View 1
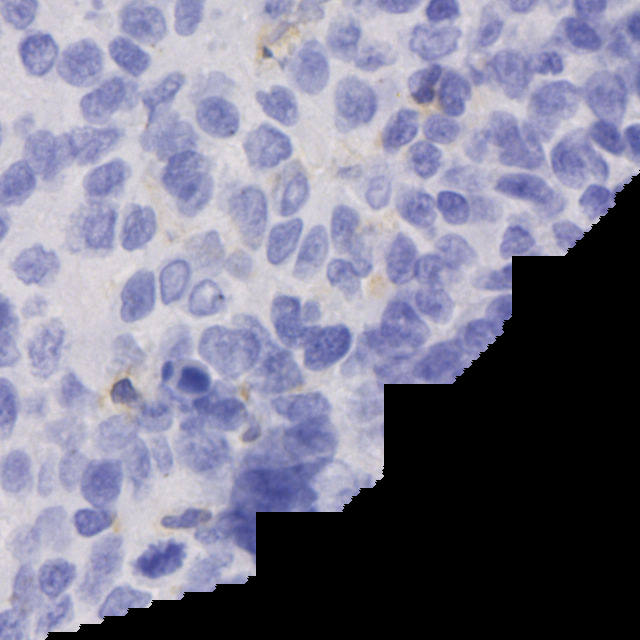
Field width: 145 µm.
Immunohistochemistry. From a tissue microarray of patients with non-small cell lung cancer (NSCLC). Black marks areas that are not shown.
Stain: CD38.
Tumor cells.
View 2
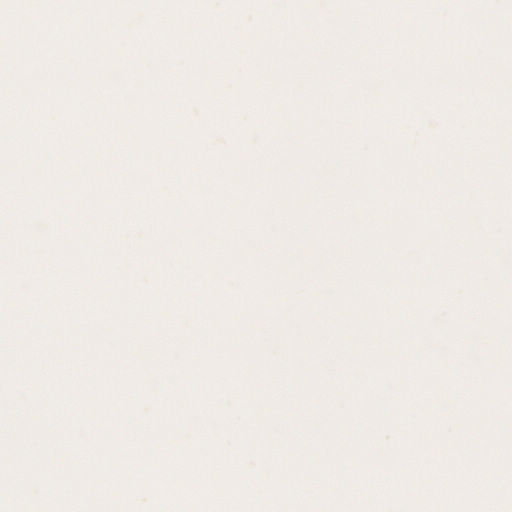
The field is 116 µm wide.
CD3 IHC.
Background.
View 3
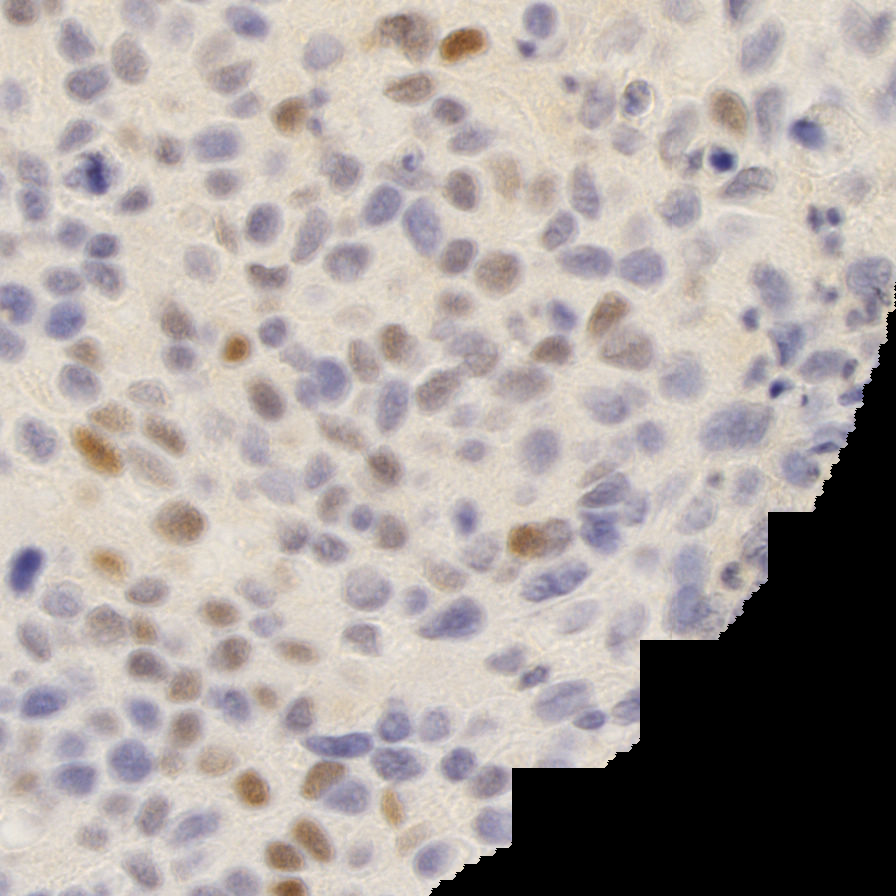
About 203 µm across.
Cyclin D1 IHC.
This field shows tumor cells.